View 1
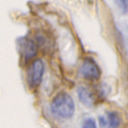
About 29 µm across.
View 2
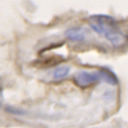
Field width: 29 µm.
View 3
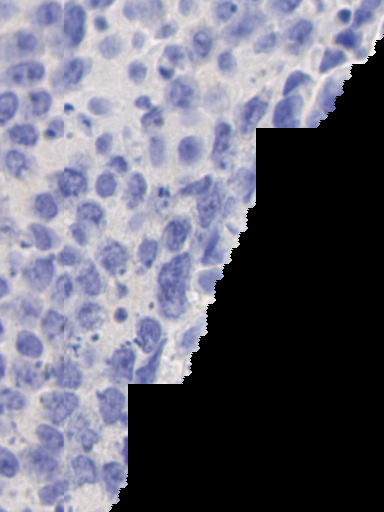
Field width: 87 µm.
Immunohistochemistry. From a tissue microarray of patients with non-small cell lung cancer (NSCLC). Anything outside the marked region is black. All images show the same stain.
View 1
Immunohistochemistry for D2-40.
The region was marked as alveoli.
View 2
The field consists mainly of alveoli.
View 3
This field shows tumor cells.